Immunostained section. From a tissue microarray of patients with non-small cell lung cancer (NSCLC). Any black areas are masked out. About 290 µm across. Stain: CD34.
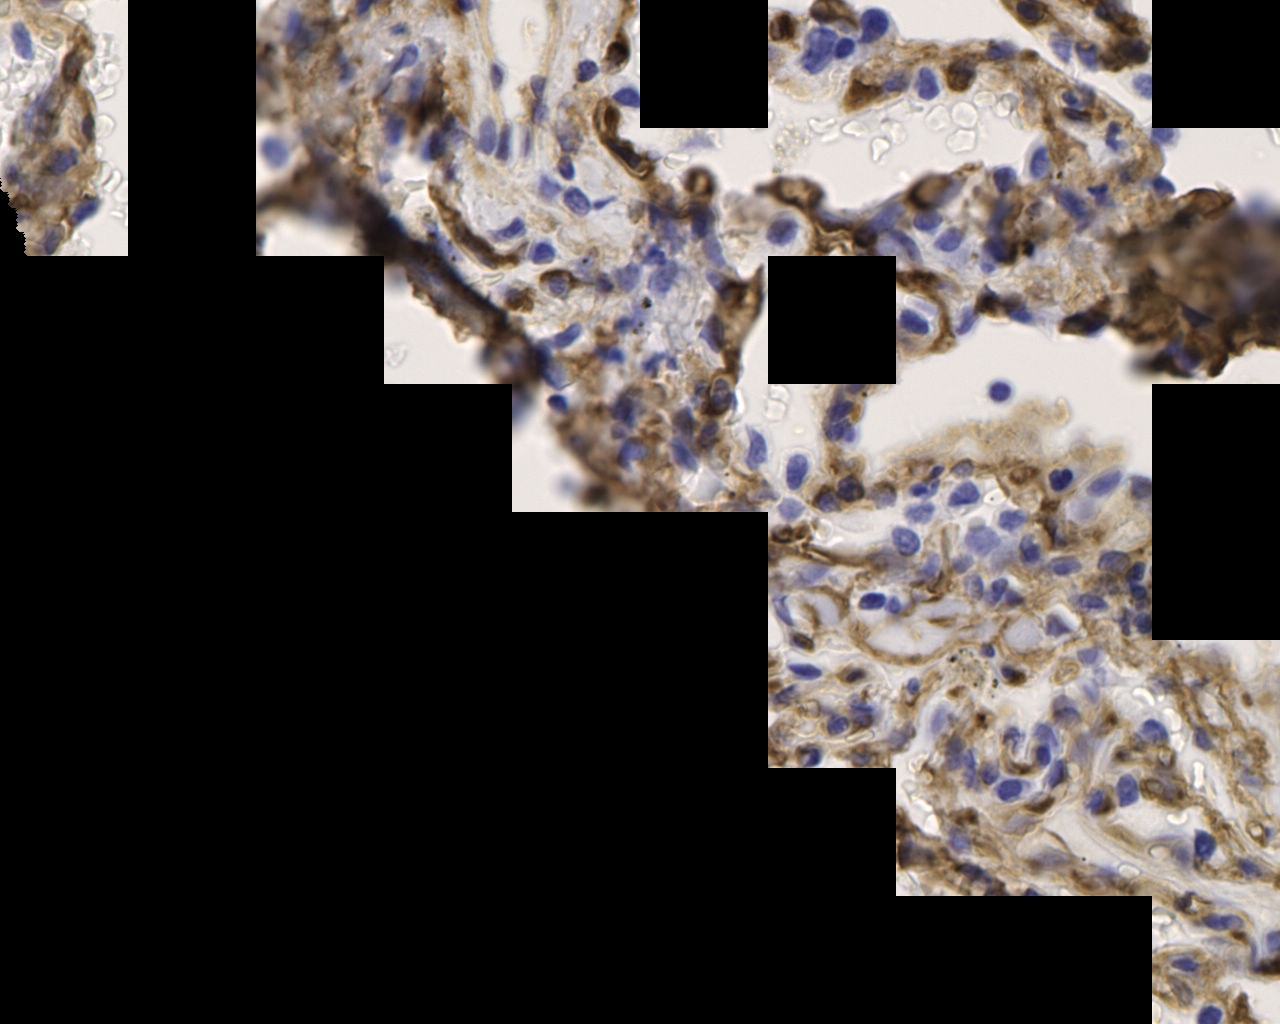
Predominantly alveoli.